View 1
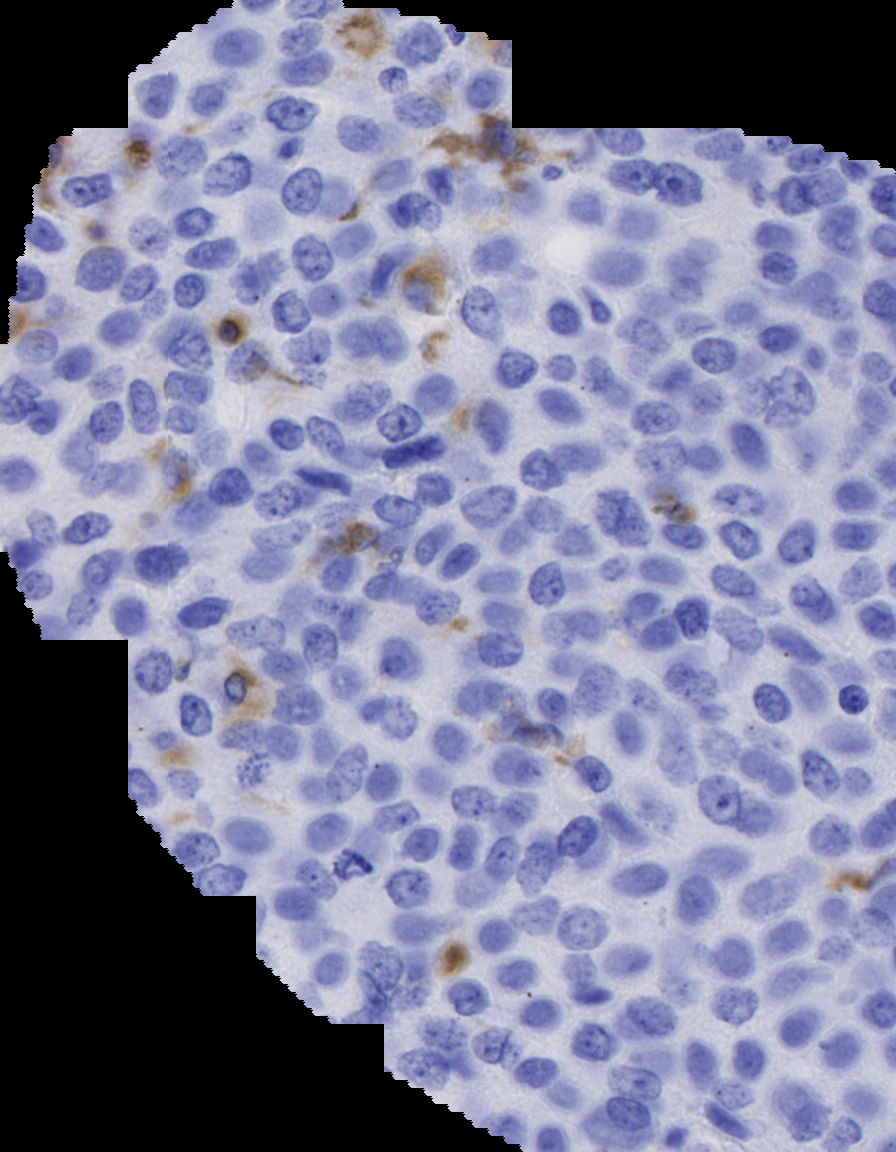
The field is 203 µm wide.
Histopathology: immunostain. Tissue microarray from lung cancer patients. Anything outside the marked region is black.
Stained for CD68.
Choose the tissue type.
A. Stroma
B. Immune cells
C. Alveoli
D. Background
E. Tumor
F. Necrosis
E. Tumor
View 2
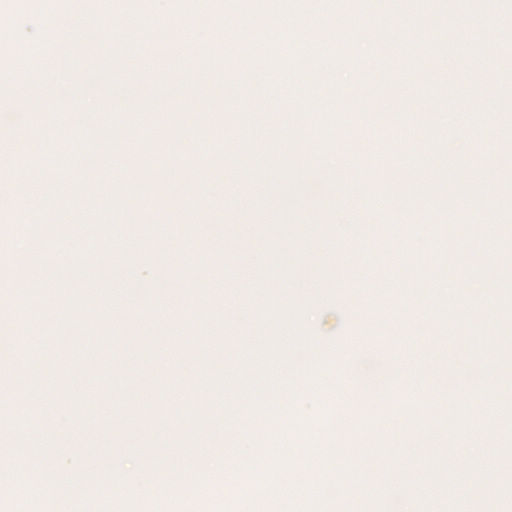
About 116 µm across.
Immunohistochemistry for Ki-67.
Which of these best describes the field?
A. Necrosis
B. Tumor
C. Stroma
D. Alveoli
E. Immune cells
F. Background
F. Background